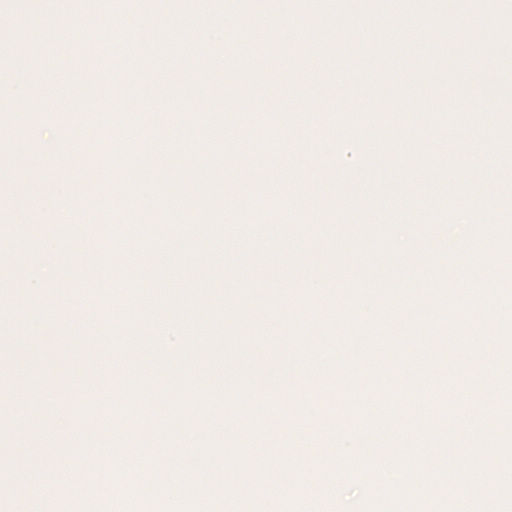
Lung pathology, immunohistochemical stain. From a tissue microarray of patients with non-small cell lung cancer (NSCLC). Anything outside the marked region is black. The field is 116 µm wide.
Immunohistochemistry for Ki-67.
Tissue type: background.